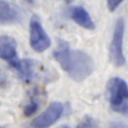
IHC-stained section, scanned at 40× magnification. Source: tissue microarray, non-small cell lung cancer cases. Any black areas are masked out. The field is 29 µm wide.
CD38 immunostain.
Predominantly alveolar tissue.